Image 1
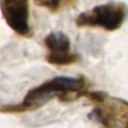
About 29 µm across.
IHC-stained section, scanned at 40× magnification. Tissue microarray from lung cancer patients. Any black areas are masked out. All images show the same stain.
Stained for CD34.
Alveoli.
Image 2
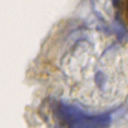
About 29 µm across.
Tissue type: alveoli.
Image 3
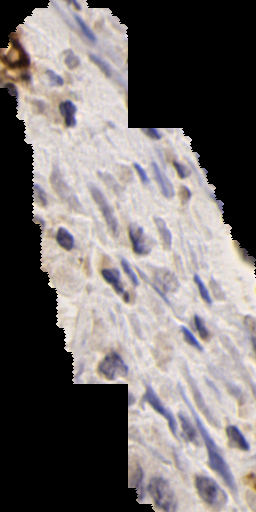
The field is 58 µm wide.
Predominantly stromal tissue.